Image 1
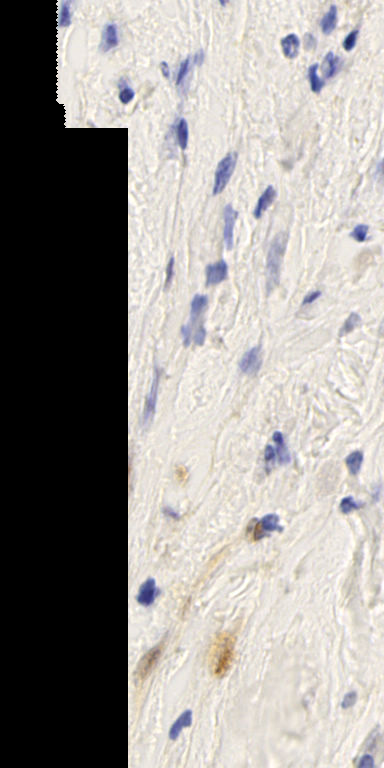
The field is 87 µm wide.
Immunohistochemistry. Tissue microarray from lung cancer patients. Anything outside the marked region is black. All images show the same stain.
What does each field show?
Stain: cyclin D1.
Stroma.
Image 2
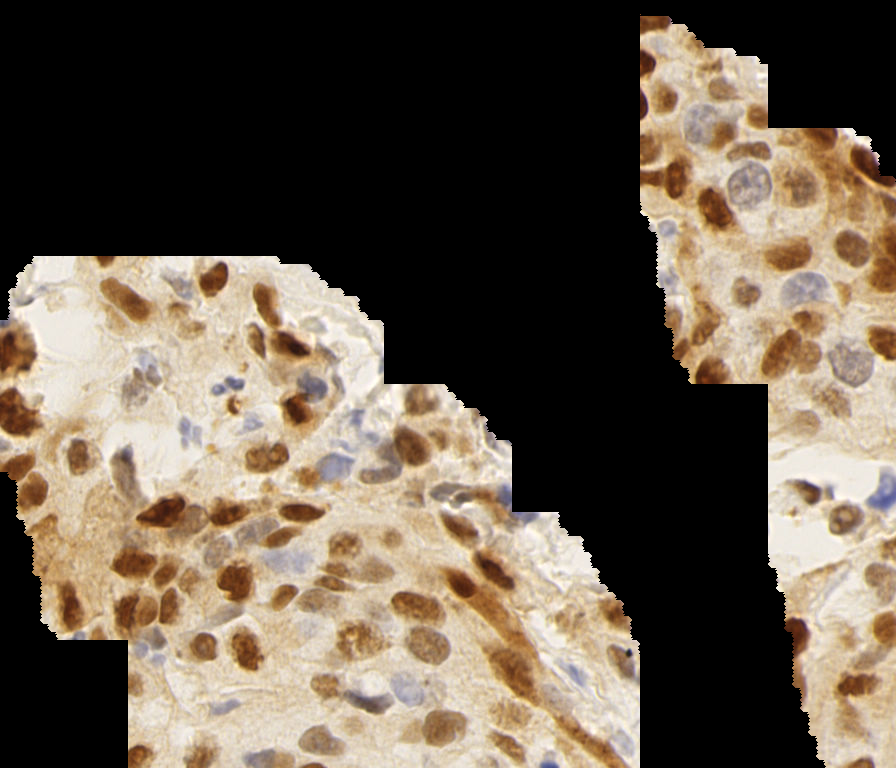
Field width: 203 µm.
Tumor tissue.
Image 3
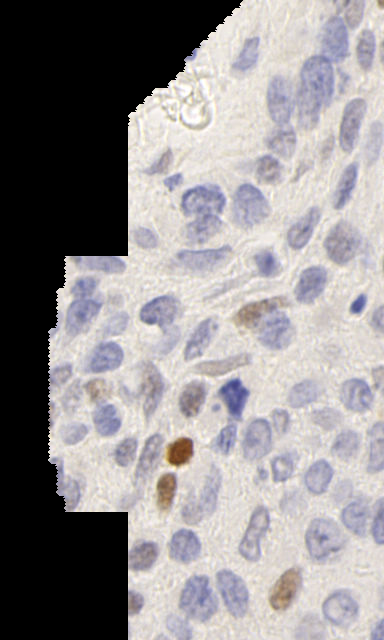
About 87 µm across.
Tumor tissue.
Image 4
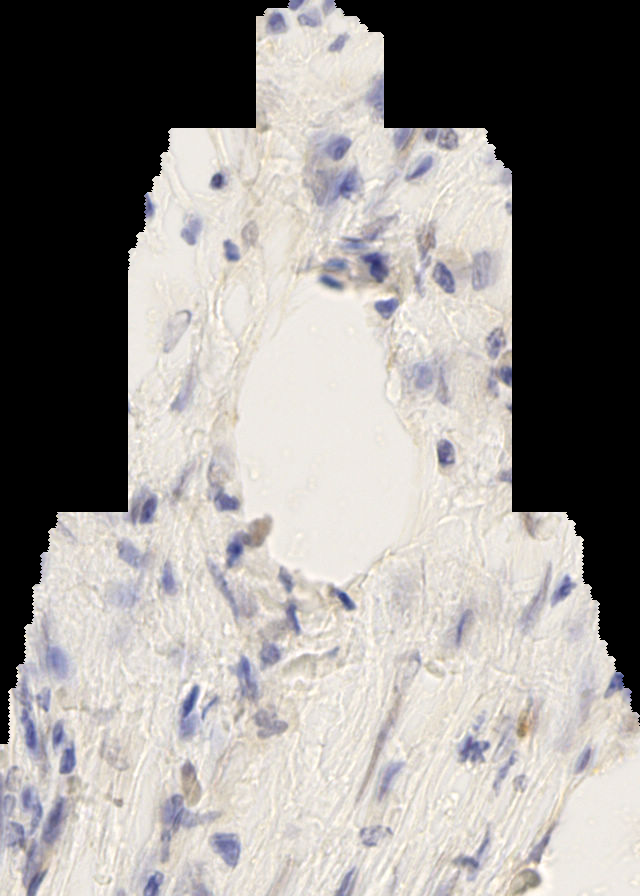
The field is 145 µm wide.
Stroma.
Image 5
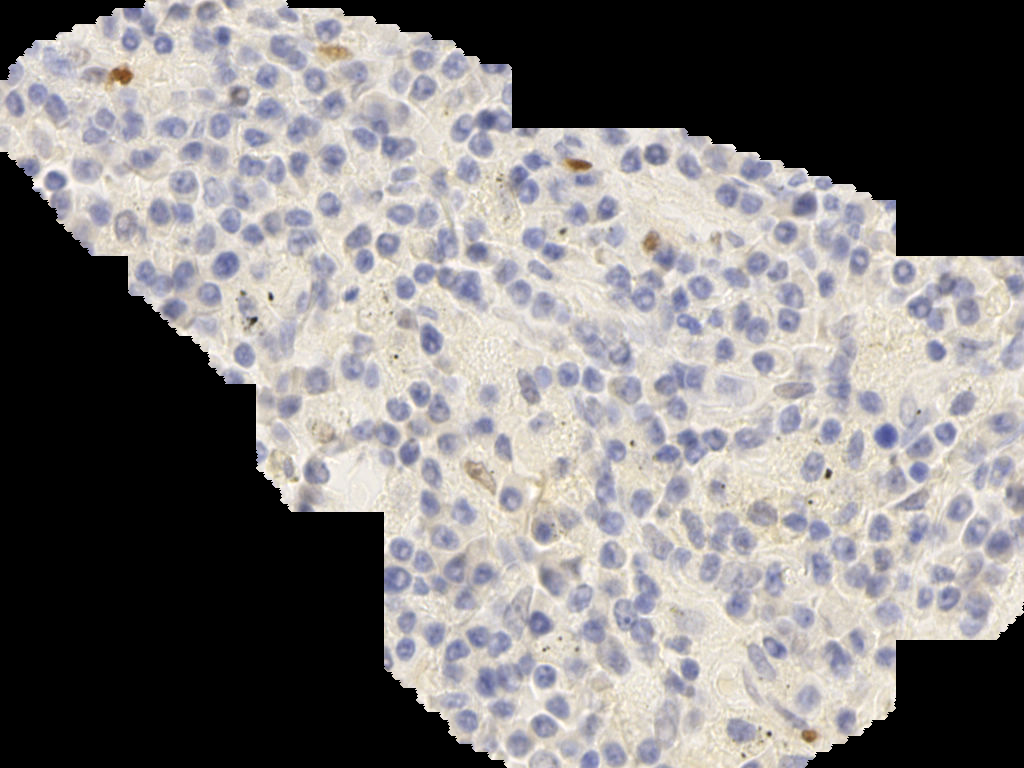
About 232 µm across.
Immune cells.